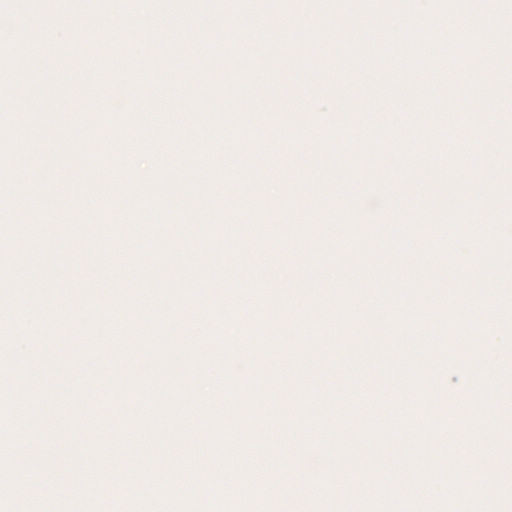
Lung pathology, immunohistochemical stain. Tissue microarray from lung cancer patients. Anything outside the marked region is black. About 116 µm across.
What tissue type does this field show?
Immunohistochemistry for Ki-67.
Background.